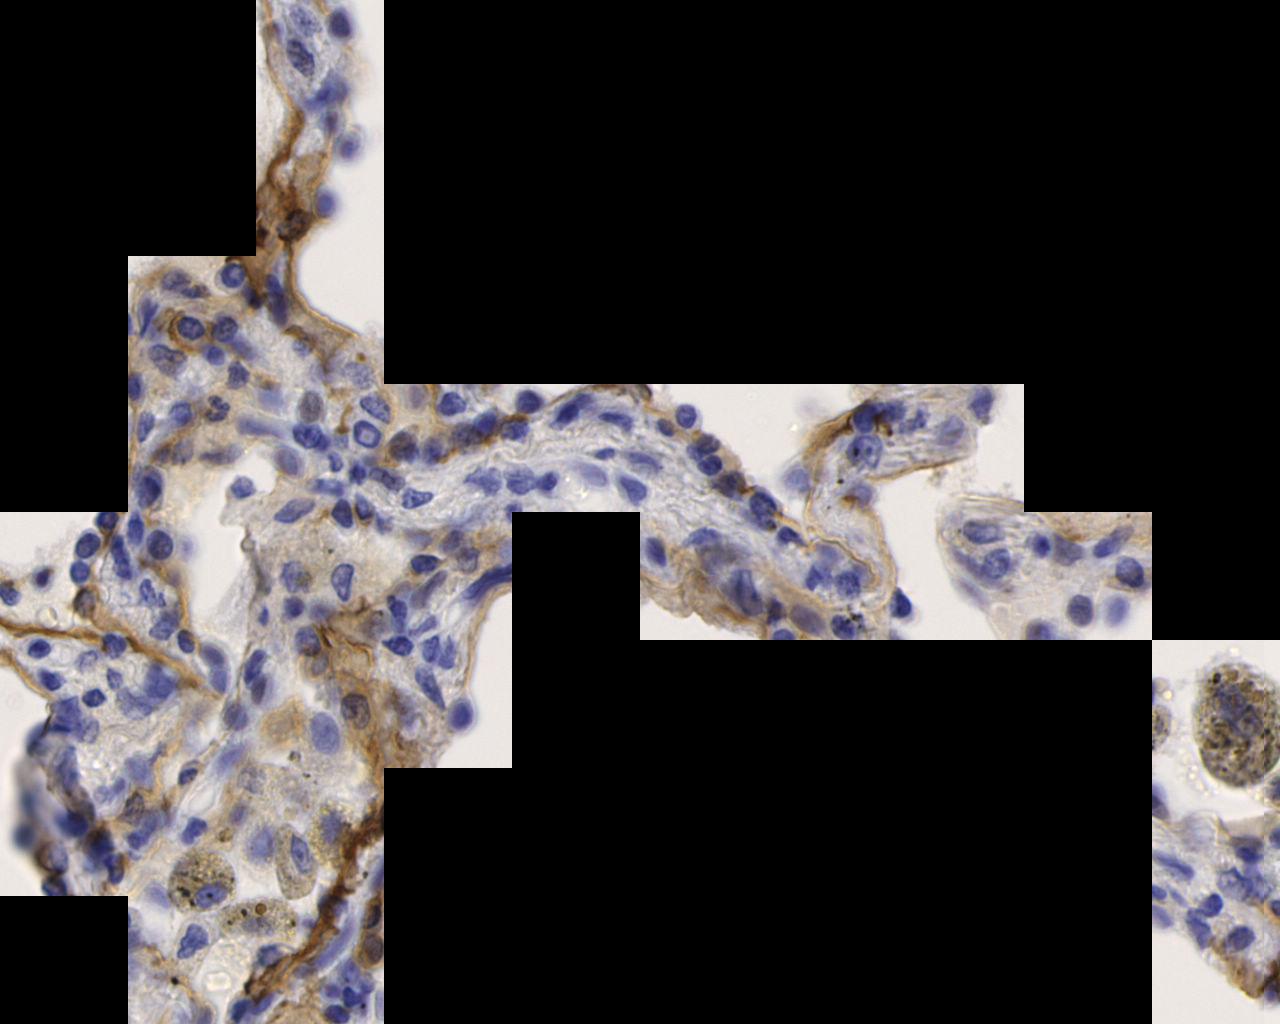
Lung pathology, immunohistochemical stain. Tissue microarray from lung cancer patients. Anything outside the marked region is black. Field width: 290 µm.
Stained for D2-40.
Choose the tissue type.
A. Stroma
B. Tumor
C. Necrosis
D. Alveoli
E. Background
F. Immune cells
D. Alveoli